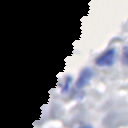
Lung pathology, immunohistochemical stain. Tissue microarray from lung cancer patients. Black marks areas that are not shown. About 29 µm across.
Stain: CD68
Tissue: alveoli